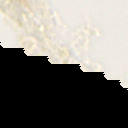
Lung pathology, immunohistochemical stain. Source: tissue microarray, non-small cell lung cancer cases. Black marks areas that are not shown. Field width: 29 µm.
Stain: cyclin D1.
{"tissue": "alveoli"}